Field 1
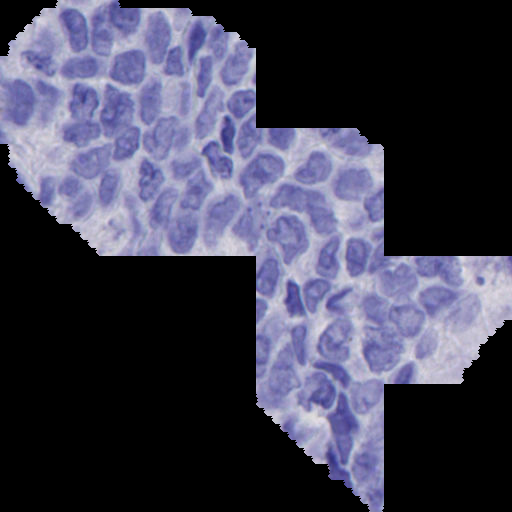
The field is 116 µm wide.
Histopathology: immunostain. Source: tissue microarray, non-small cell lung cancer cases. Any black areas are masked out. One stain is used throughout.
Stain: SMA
Tissue: tumor
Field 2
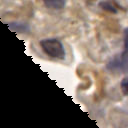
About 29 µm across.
Tissue: alveoli